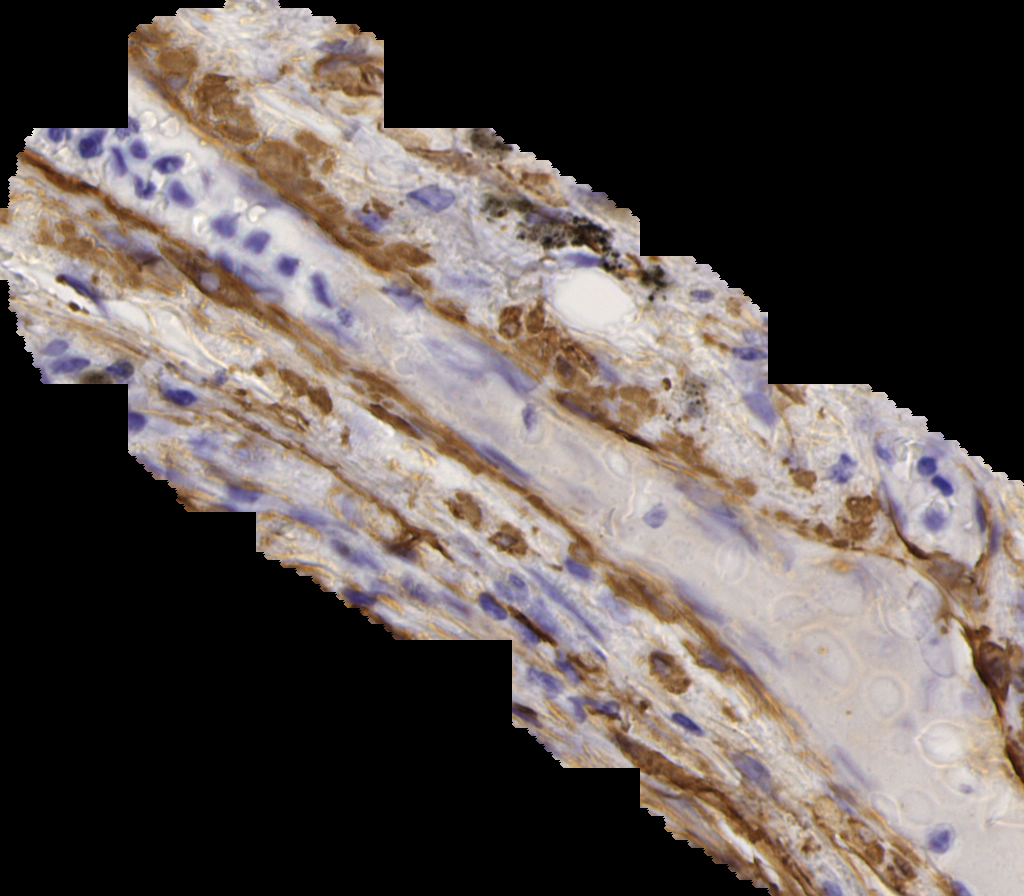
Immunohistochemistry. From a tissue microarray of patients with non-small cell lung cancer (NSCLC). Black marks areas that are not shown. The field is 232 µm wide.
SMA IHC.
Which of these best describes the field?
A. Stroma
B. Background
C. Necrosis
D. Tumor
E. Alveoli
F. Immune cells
A. Stroma